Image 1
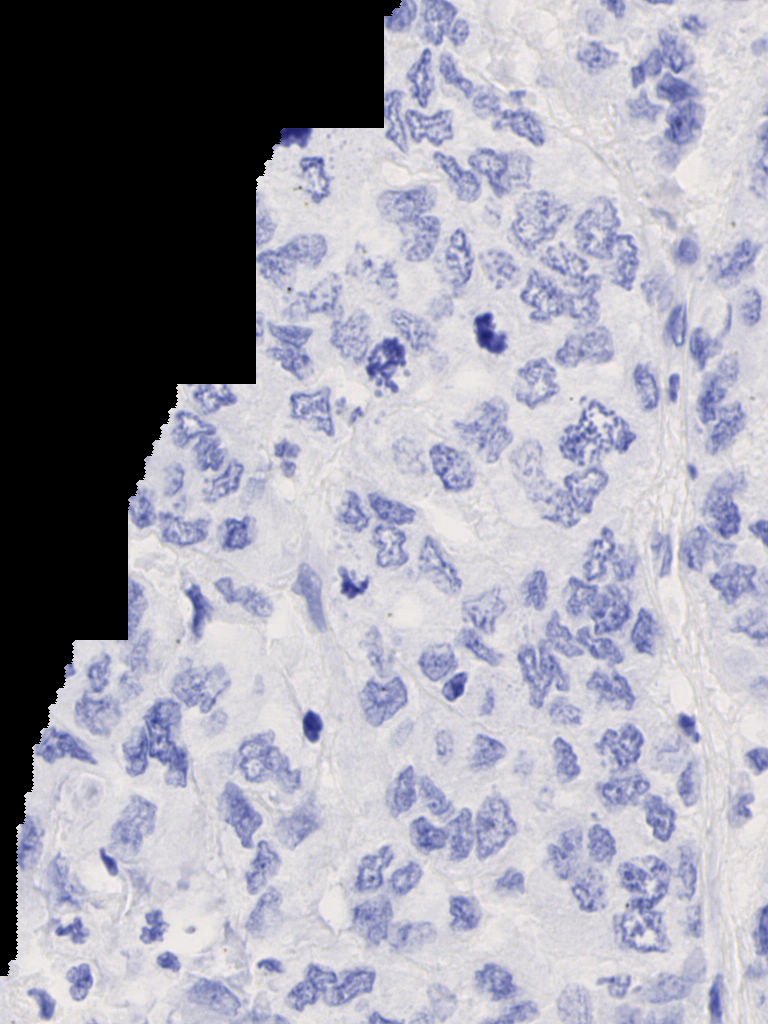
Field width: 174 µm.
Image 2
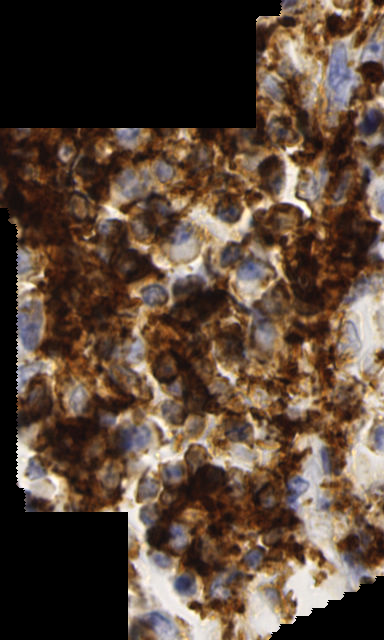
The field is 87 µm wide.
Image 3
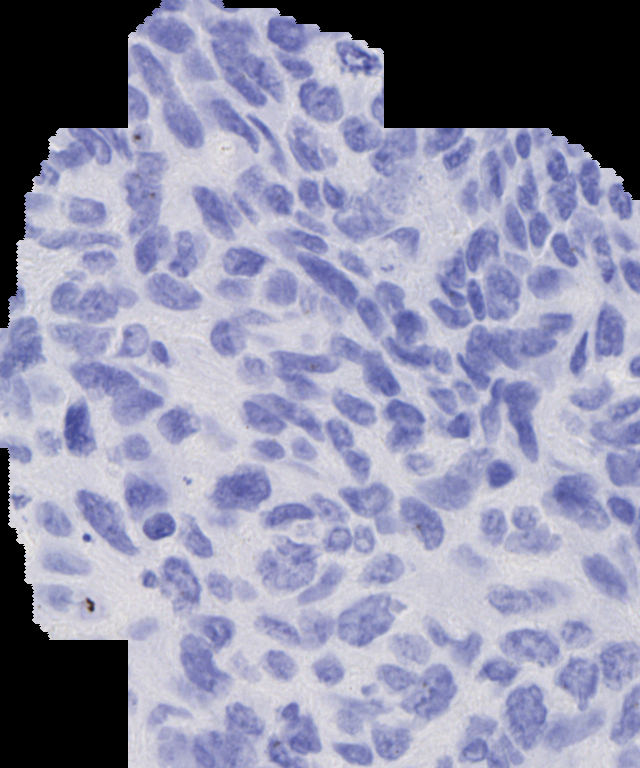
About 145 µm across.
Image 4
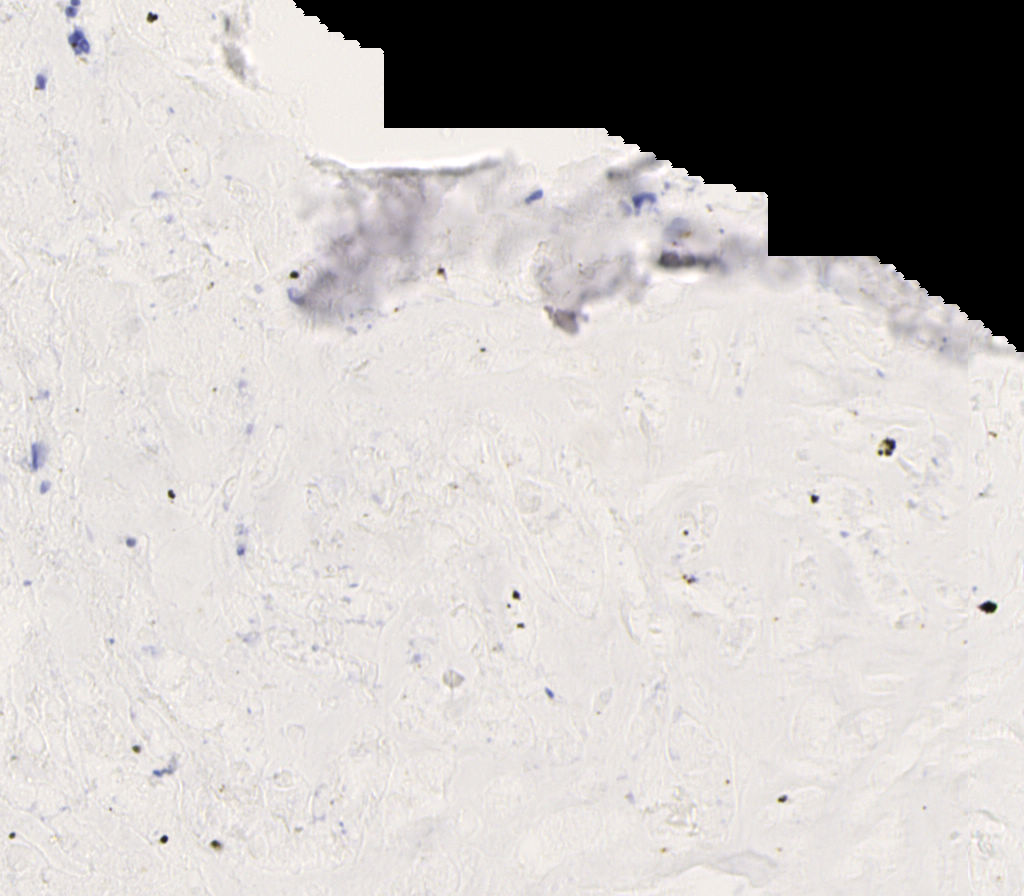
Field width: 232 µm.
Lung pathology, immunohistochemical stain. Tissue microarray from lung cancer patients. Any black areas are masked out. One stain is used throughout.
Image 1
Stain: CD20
Tissue: tumor
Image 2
Tissue: immune cells
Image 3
Tissue: tumor
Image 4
Tissue: necrosis